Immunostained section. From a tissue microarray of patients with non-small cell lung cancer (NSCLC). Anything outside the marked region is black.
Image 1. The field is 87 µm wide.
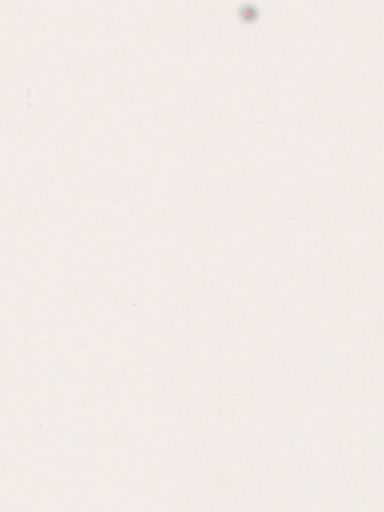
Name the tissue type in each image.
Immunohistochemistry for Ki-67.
Background.
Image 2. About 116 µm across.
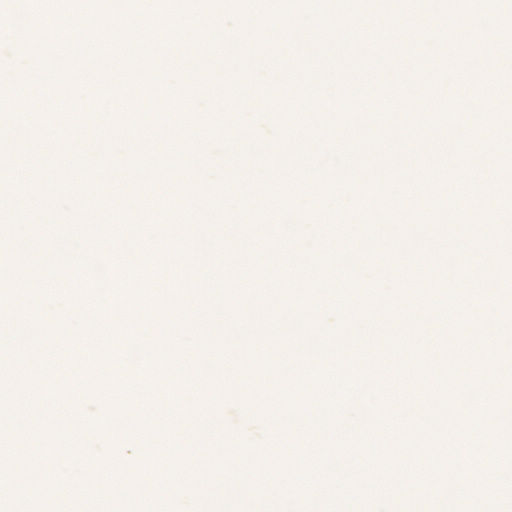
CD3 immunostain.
Background.
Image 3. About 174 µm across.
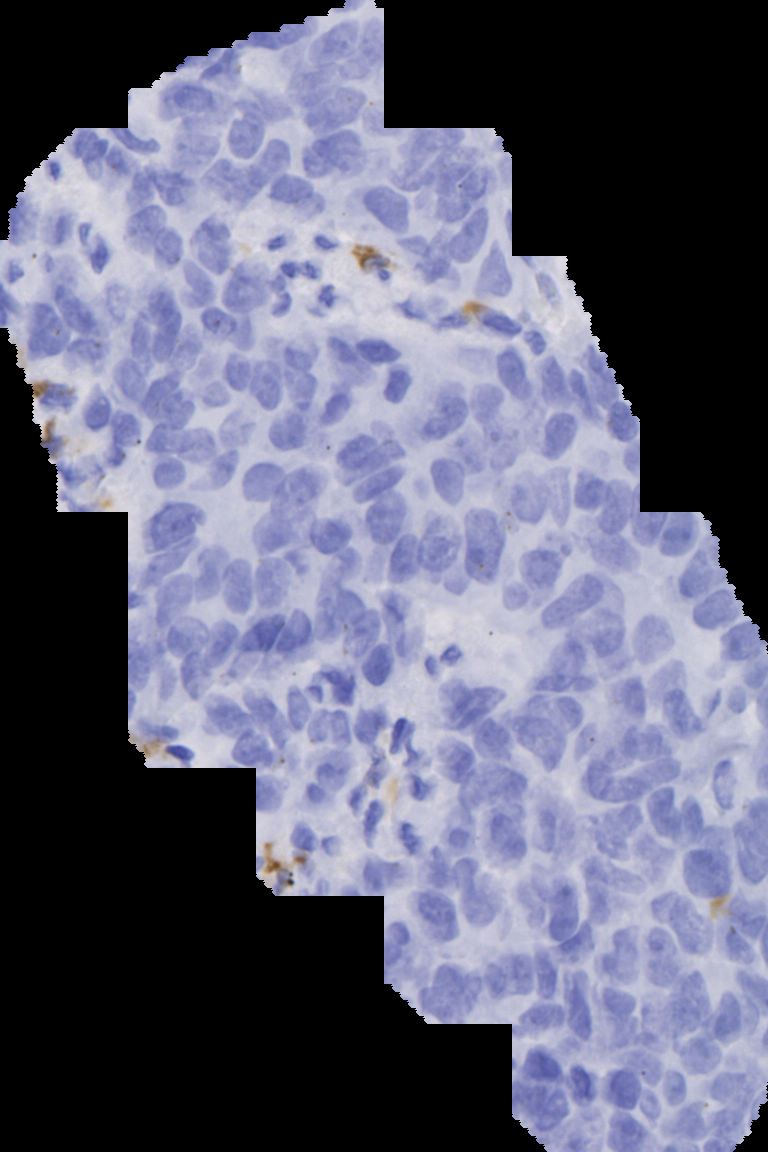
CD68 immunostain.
Tumor.